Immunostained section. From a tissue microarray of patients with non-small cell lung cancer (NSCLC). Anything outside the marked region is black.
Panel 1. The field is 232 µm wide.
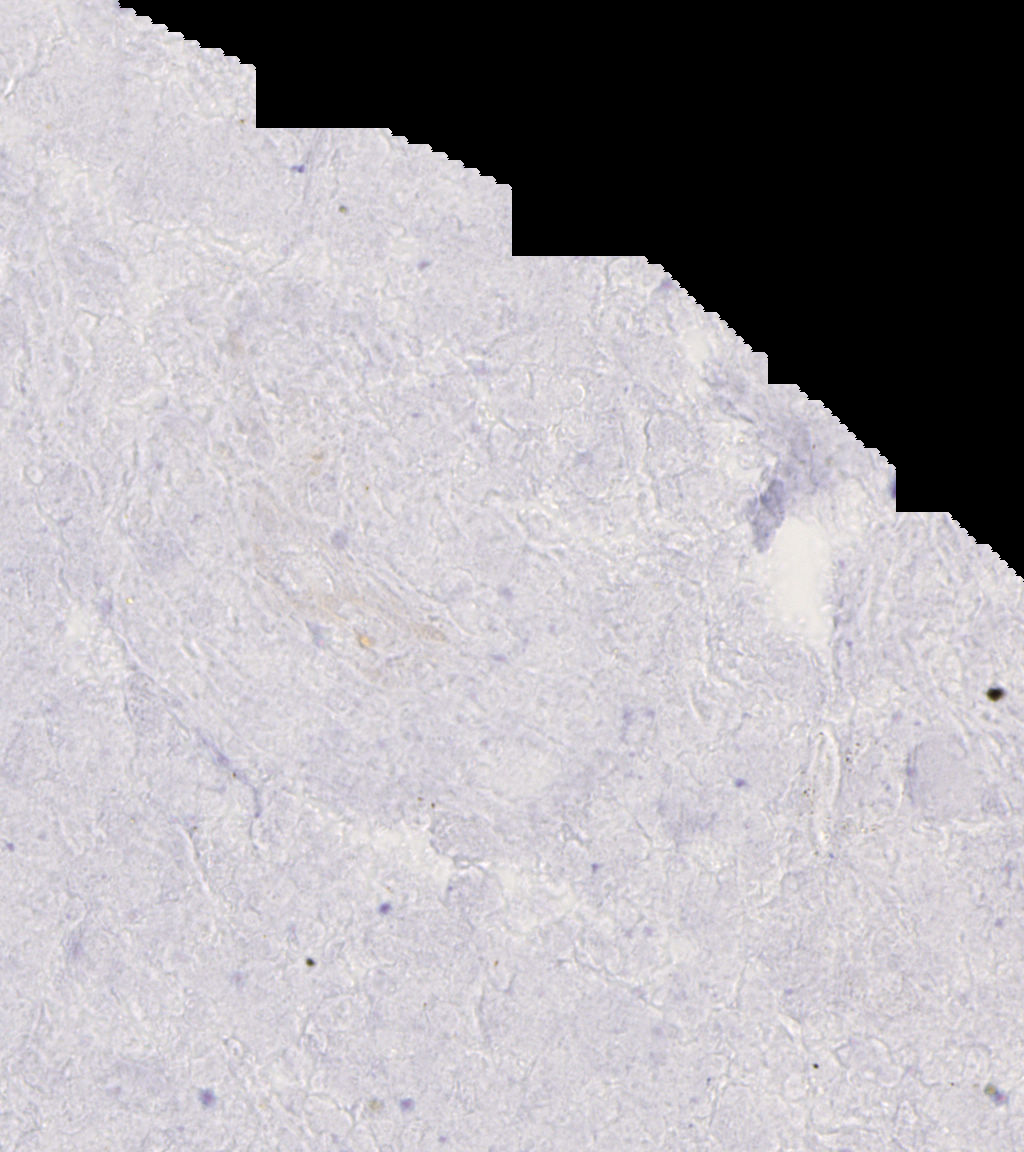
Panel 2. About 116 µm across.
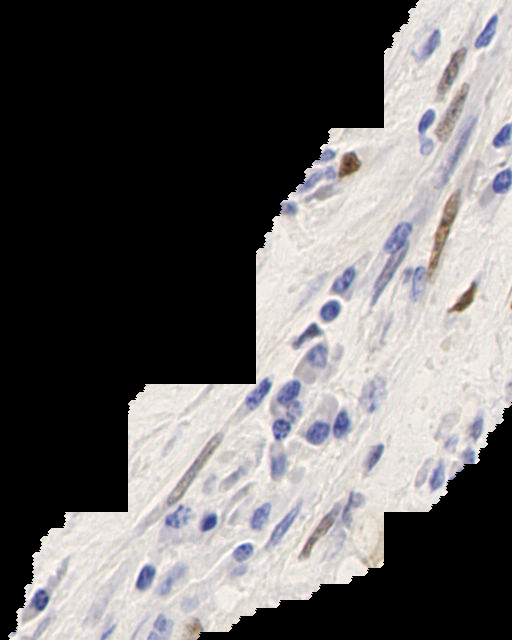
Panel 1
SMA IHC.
Necrotic tissue.
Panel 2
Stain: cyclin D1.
Predominantly stromal tissue.